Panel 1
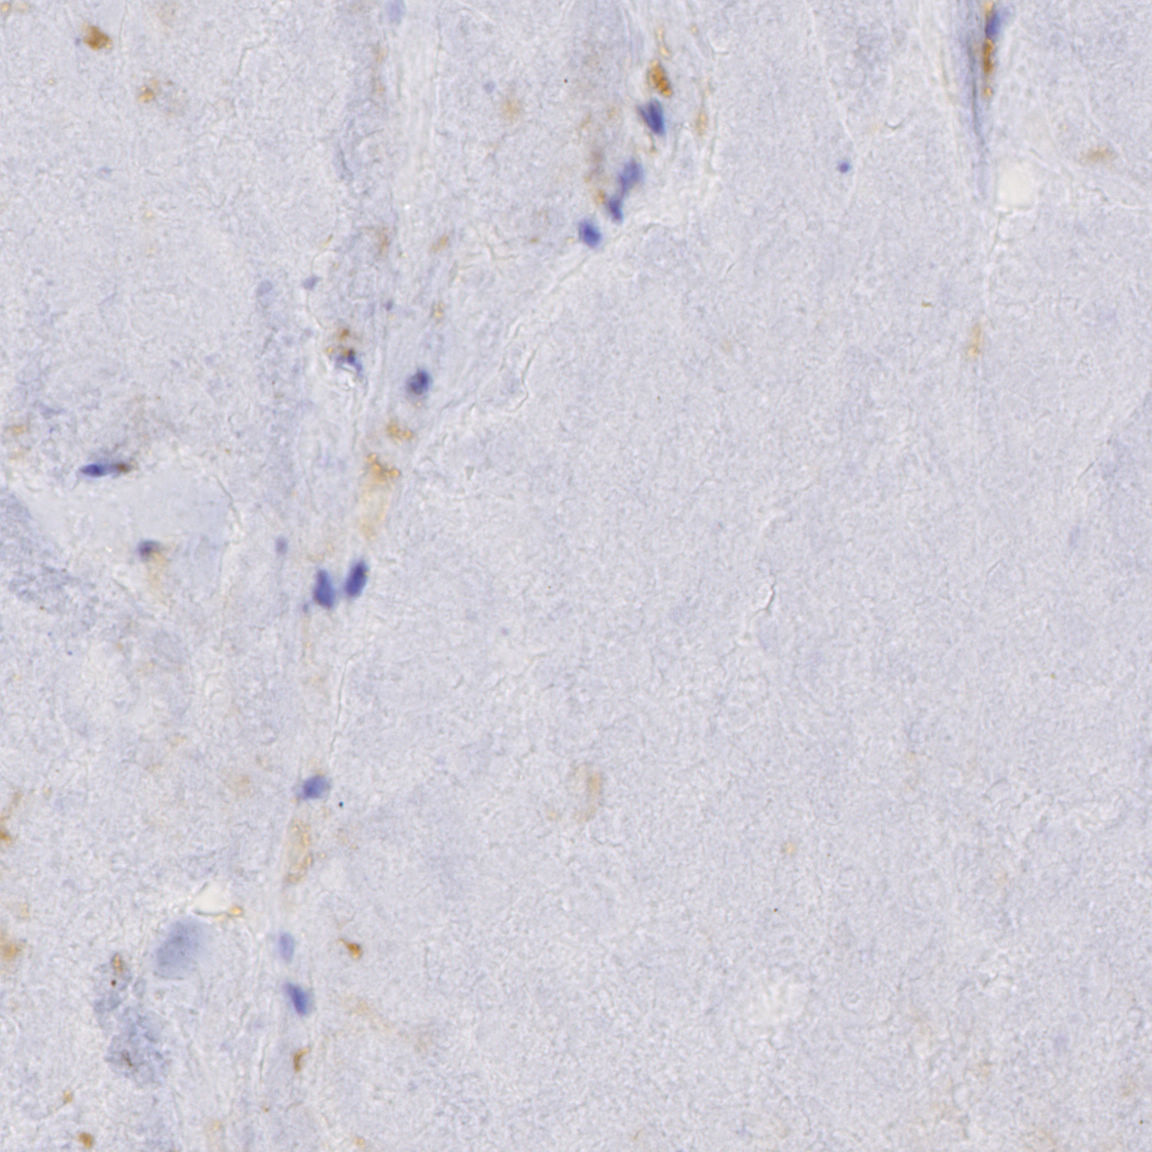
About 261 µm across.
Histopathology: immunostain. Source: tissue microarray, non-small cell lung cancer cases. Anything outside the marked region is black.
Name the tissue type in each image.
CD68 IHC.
Necrotic tissue.
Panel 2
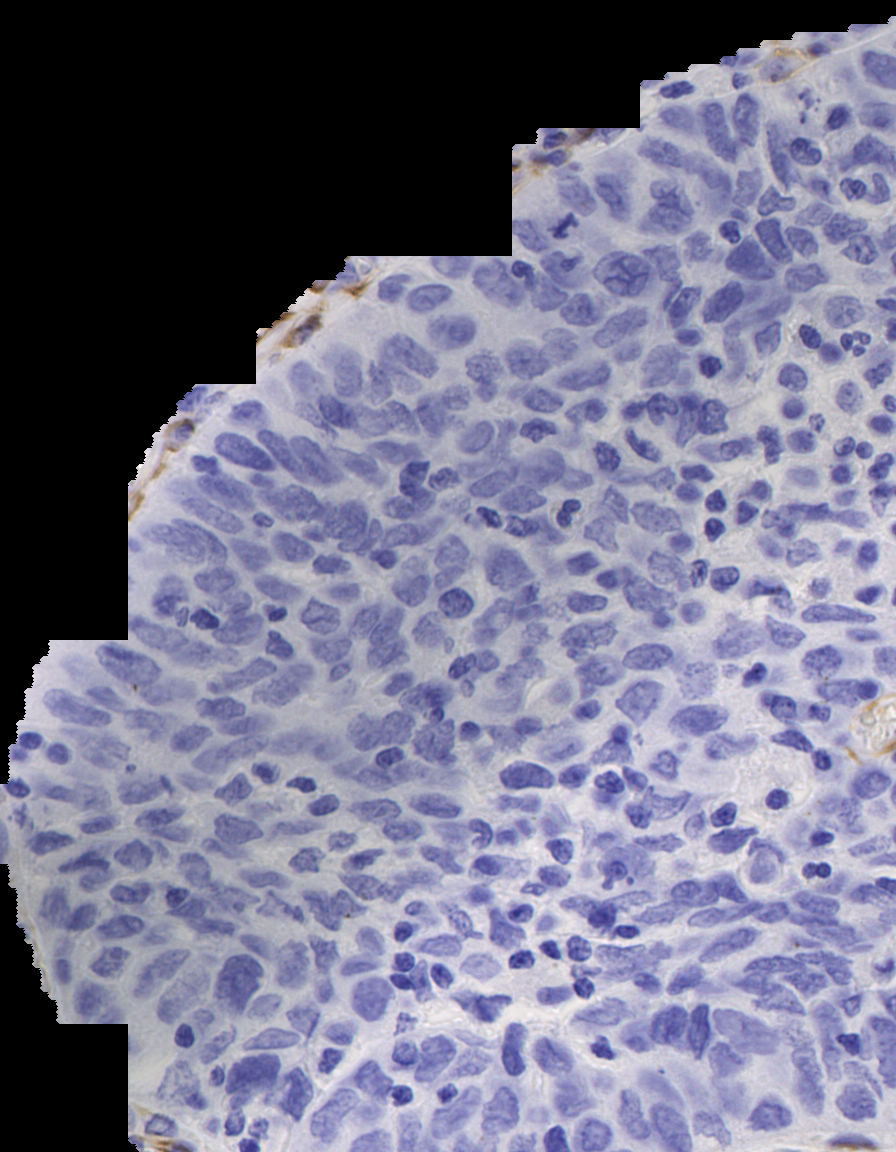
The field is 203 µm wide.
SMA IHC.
Tumor tissue.
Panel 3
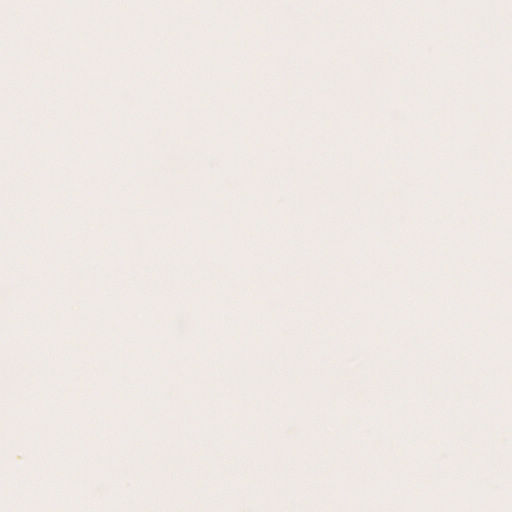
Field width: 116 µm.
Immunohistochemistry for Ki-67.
Background.